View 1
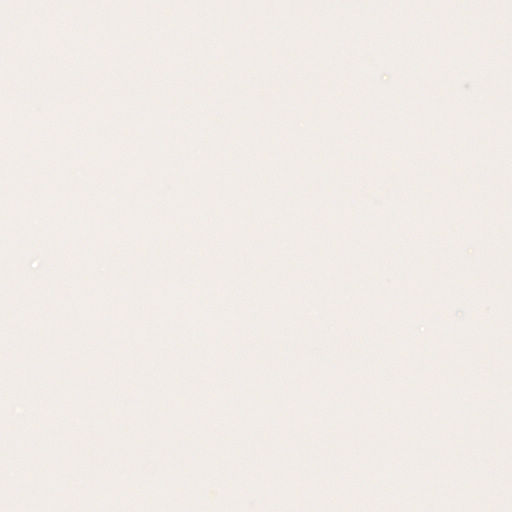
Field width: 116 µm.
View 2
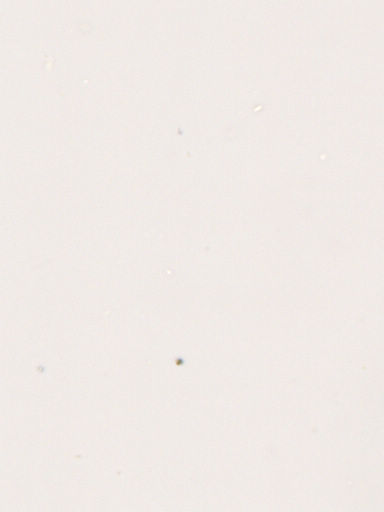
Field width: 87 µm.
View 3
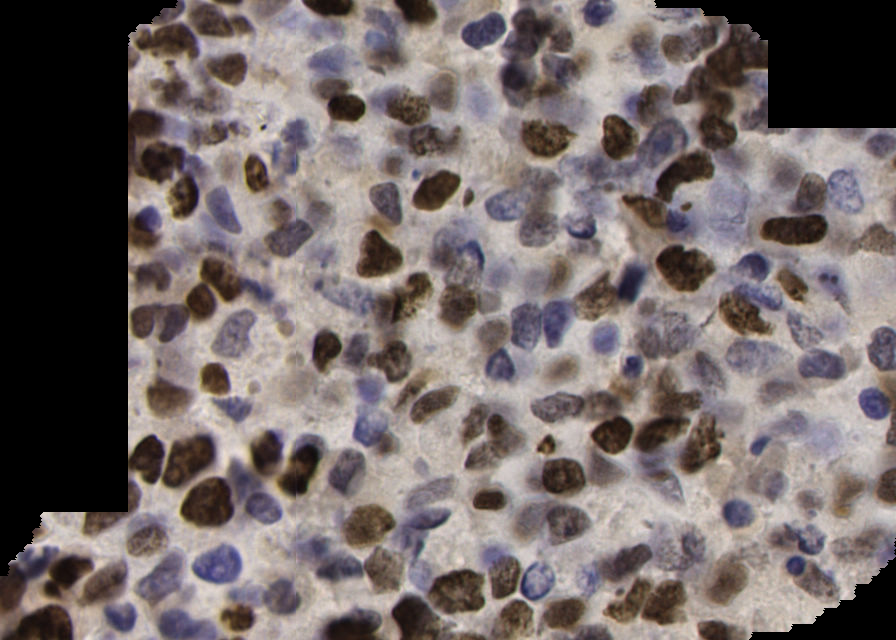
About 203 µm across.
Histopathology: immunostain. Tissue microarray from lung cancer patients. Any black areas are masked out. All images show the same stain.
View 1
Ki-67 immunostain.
Tissue type: background.
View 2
Tissue type: background.
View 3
The region was marked as tumor cells.